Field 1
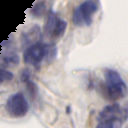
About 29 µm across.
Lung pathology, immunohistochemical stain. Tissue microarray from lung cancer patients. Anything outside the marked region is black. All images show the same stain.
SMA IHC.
Tissue type: alveolar tissue.
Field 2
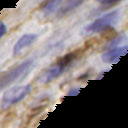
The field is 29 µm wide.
The field consists mainly of stroma.
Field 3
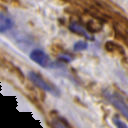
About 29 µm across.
The field consists mainly of stroma.